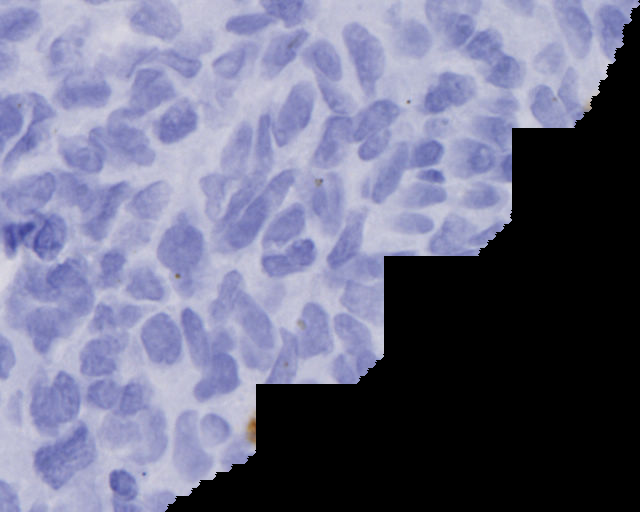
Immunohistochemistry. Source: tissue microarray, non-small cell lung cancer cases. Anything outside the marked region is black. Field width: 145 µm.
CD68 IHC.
This field shows tumor.